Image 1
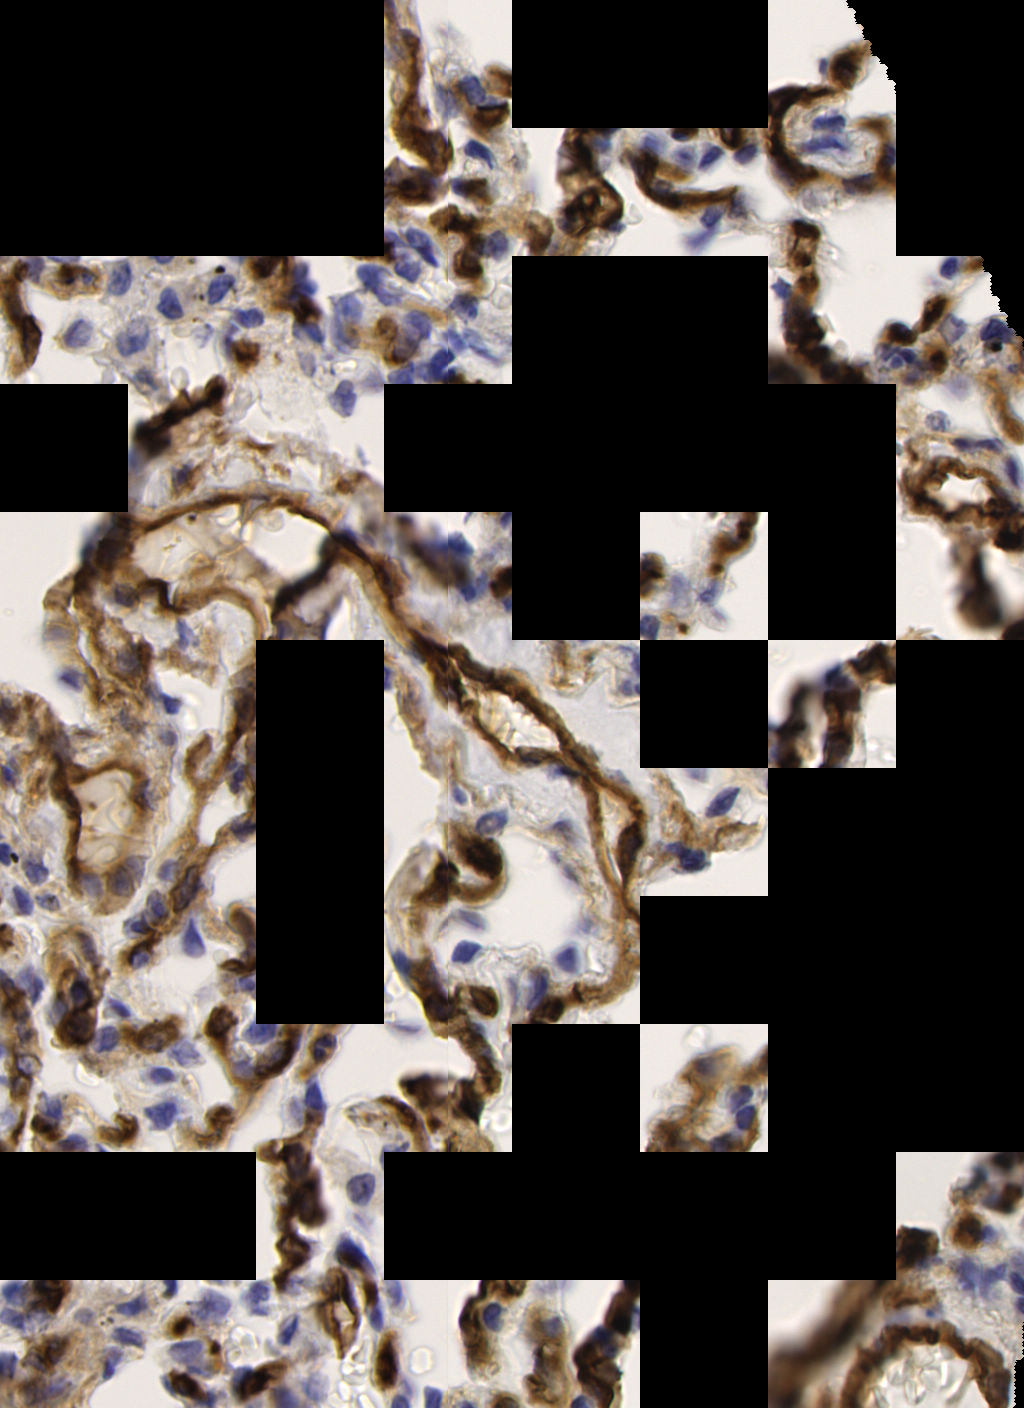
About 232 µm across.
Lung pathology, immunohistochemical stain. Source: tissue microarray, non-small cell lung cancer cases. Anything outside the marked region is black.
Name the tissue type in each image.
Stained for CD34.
Alveoli.
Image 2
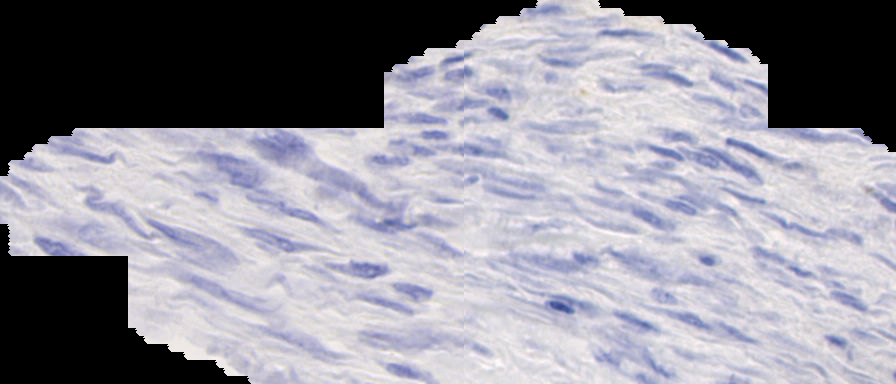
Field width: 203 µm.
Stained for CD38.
Stroma.